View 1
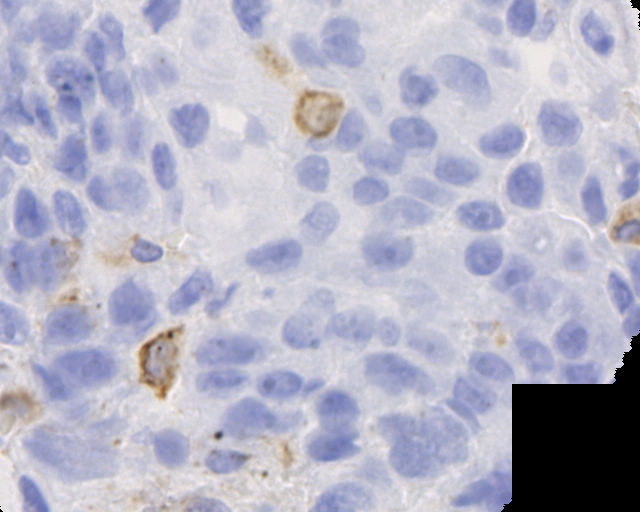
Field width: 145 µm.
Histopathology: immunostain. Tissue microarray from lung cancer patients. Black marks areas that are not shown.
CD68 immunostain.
{"tissue": "tumor"}
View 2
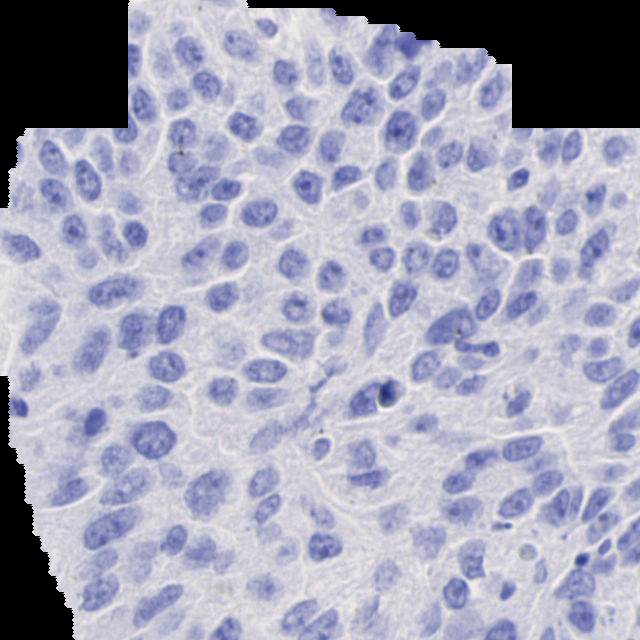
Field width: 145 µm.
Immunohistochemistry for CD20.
{"tissue": "tumor"}